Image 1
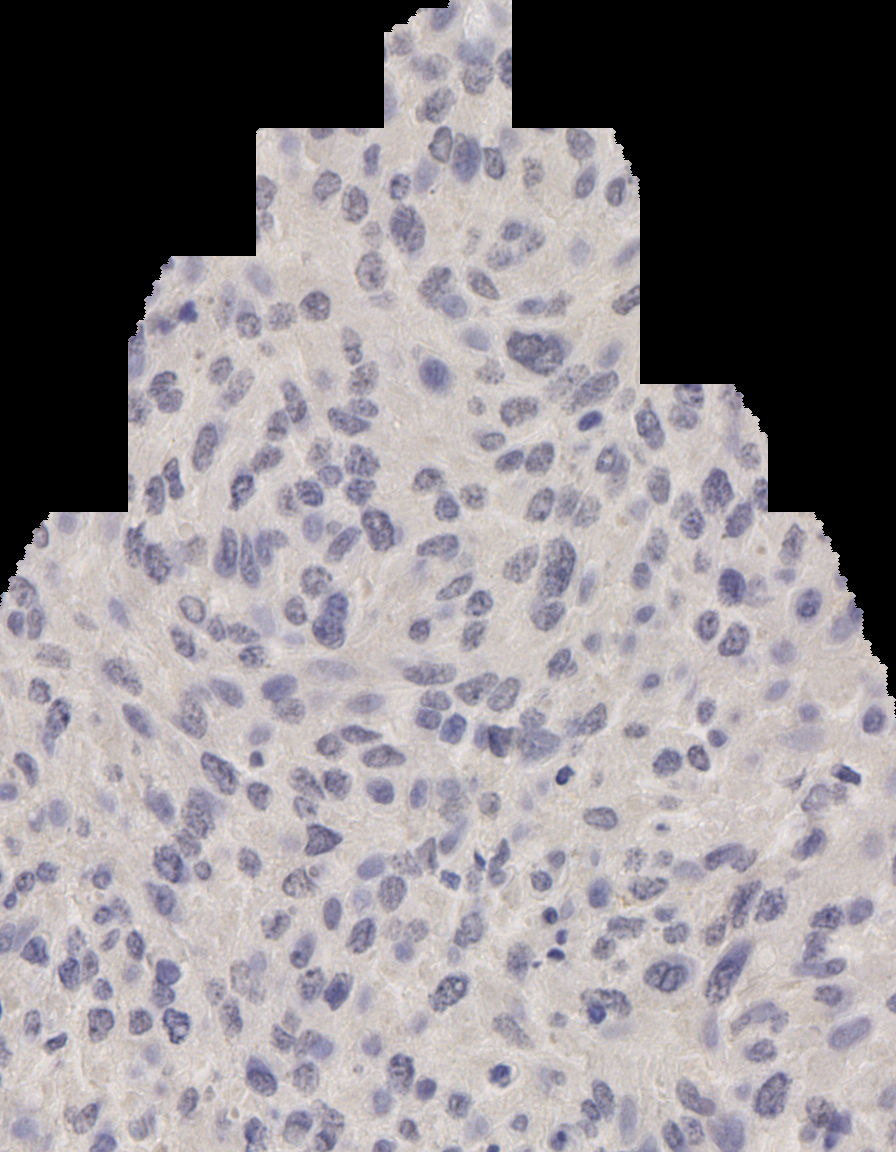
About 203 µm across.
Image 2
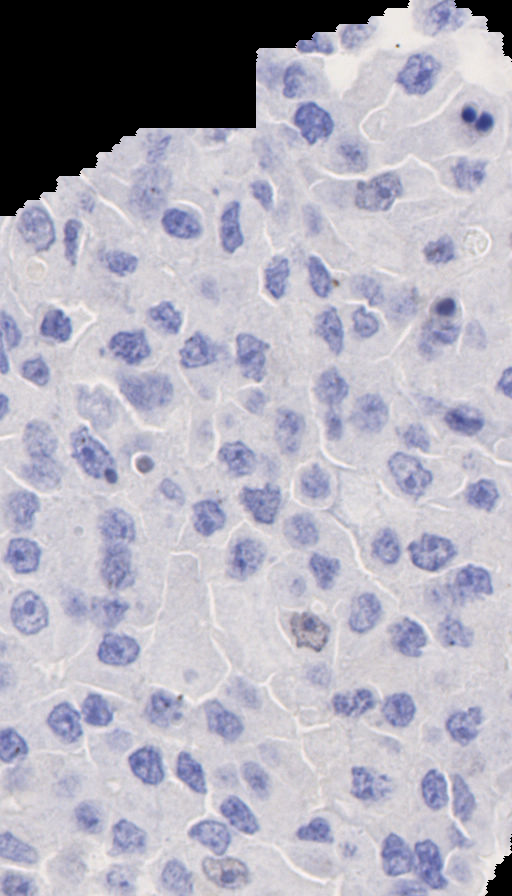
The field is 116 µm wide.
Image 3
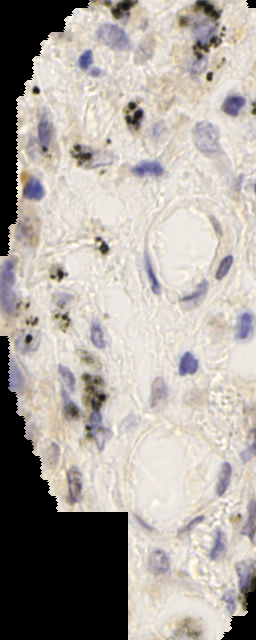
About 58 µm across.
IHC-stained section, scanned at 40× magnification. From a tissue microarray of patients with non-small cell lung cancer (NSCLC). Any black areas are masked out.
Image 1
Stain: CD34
Tissue: tumor
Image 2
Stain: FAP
Tissue: tumor
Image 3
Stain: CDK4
Tissue: stroma